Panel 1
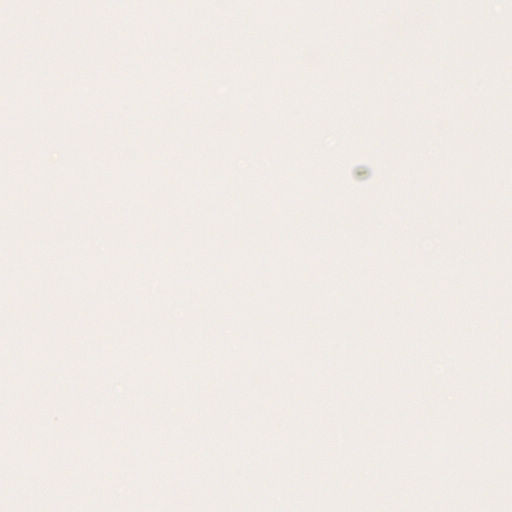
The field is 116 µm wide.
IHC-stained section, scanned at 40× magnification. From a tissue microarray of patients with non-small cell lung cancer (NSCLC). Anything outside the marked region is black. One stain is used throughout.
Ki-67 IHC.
Background.
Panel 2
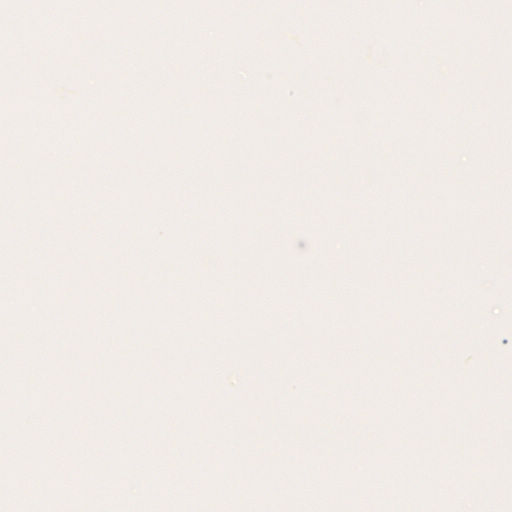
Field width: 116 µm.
Background.
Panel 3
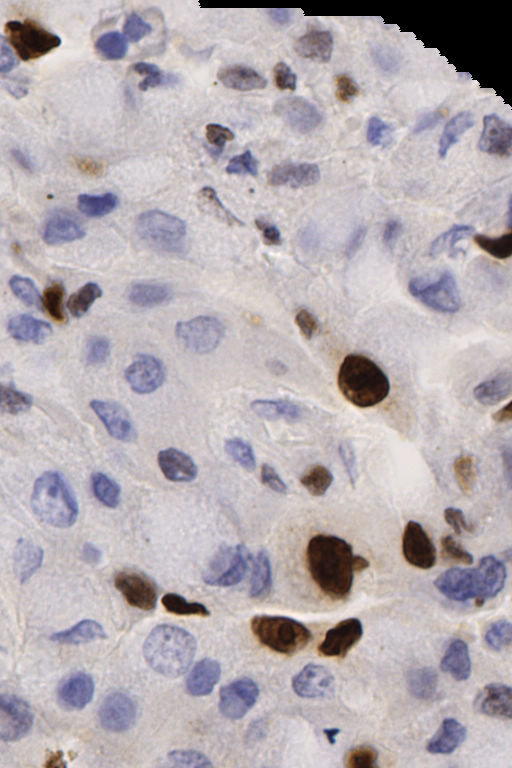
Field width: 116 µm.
Tissue type: tumor tissue.